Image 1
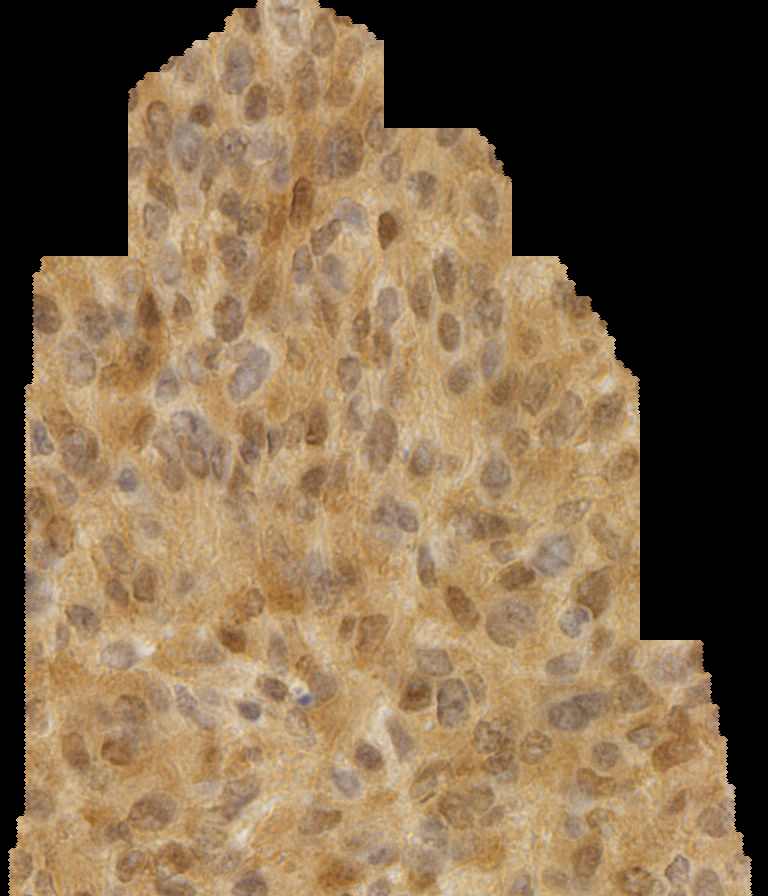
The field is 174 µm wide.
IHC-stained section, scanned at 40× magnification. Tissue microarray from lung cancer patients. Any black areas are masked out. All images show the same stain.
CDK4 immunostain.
Predominantly tumor.
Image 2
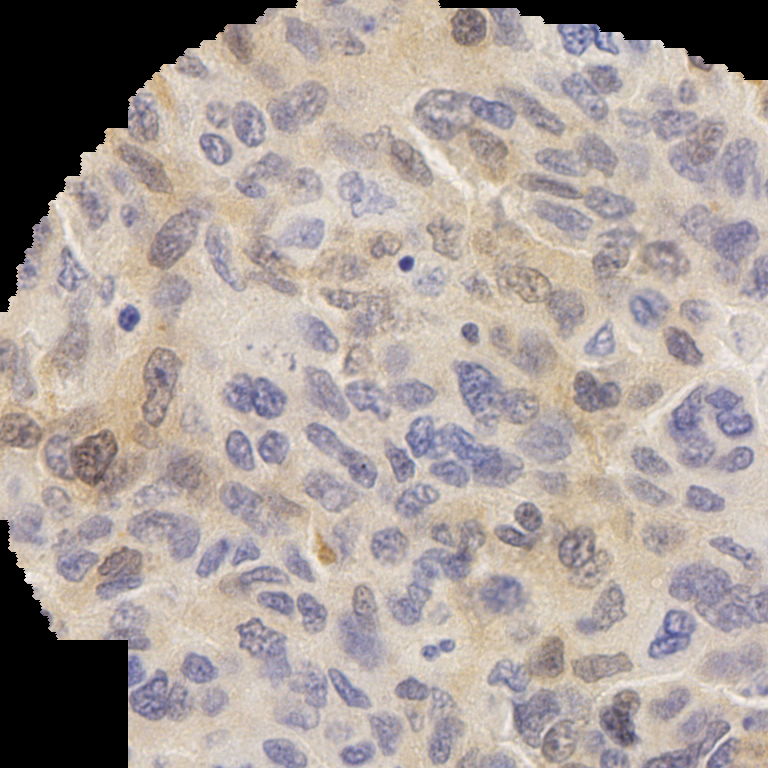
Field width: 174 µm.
Predominantly tumor.